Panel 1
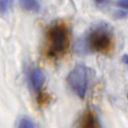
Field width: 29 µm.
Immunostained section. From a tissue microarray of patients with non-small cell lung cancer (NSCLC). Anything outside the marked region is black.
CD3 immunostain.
This field shows alveolar tissue.
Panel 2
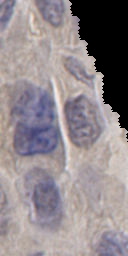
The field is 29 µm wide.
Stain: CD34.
This field shows tumor cells.
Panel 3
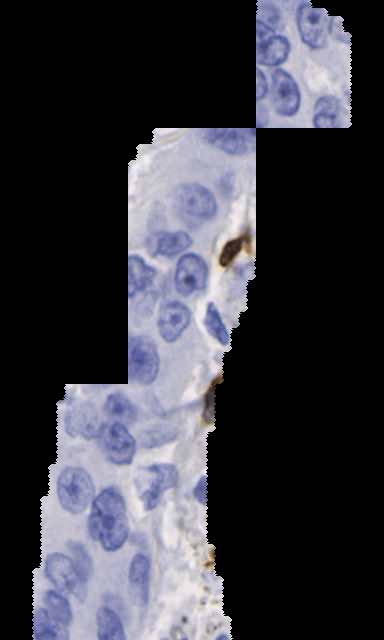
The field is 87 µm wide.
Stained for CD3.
The region was marked as tumor cells.
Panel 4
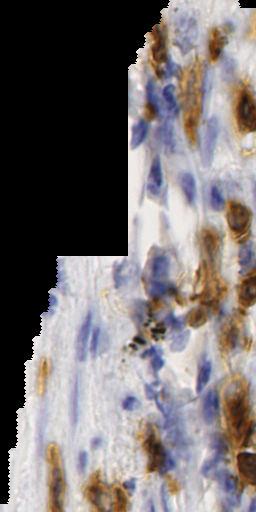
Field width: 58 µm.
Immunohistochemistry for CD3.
The field consists mainly of stromal tissue.